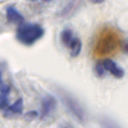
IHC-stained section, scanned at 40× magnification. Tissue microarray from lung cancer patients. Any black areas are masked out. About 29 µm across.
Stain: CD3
Tissue: alveoli